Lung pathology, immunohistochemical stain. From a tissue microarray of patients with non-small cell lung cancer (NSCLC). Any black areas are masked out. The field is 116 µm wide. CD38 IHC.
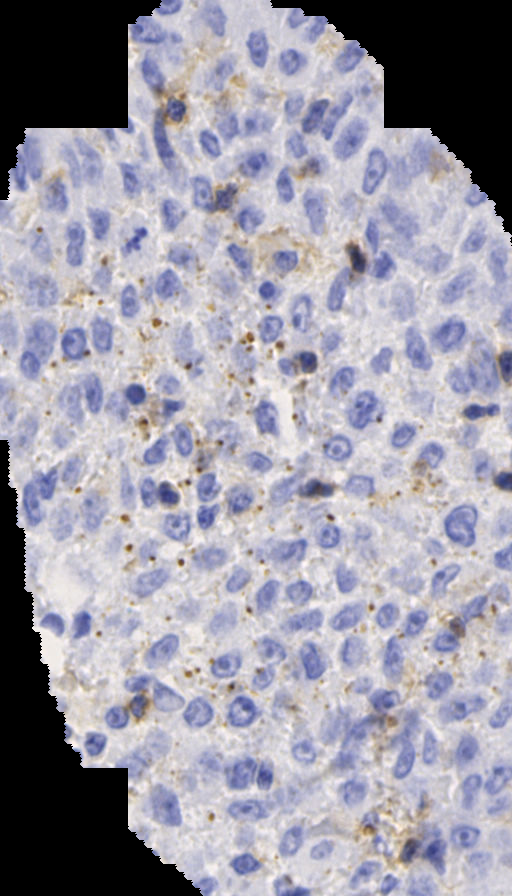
The field consists mainly of tumor cells.